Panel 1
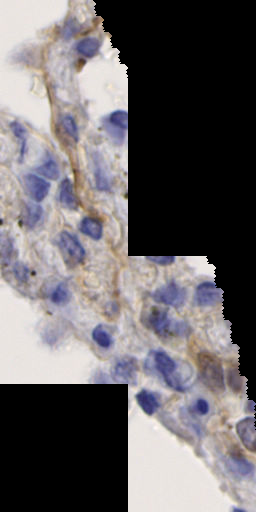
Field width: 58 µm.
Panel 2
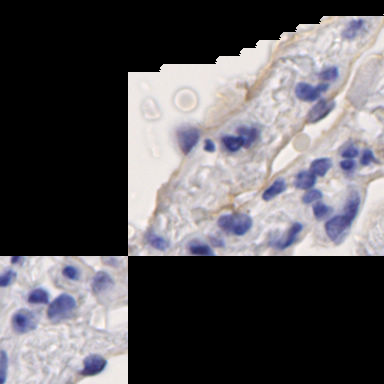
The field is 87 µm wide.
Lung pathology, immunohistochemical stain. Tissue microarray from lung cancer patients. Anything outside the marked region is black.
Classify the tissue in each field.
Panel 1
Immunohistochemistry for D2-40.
Alveoli.
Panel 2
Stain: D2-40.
Alveoli.